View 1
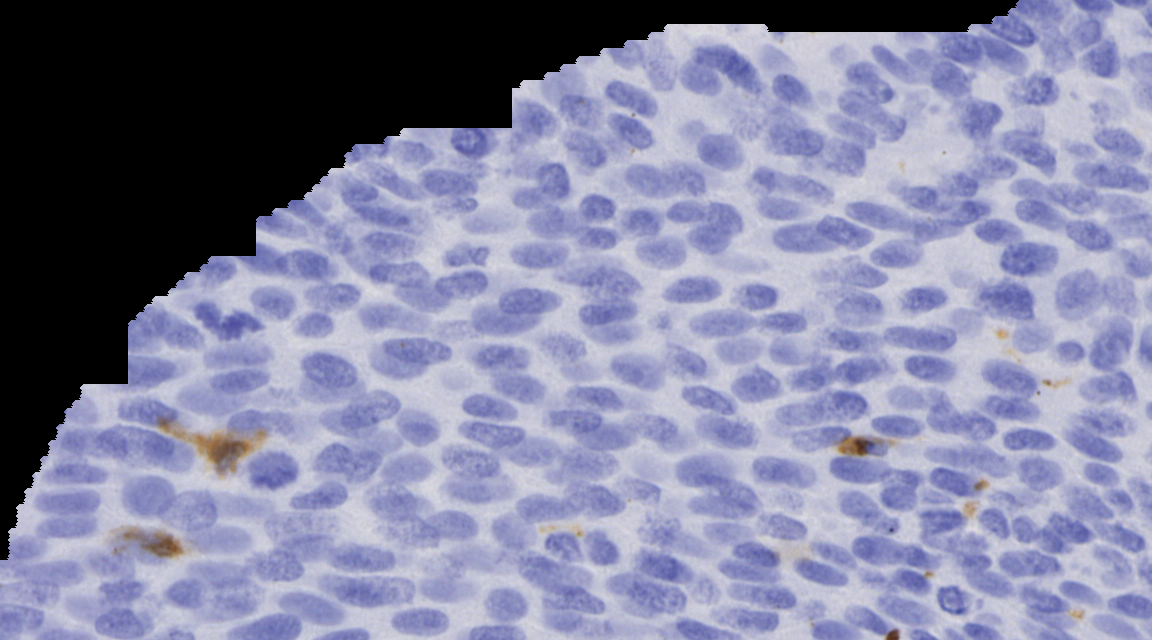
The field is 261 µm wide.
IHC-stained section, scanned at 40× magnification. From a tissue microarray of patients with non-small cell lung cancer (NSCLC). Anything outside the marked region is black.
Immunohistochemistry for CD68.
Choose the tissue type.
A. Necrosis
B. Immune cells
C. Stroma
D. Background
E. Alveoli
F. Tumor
F. Tumor
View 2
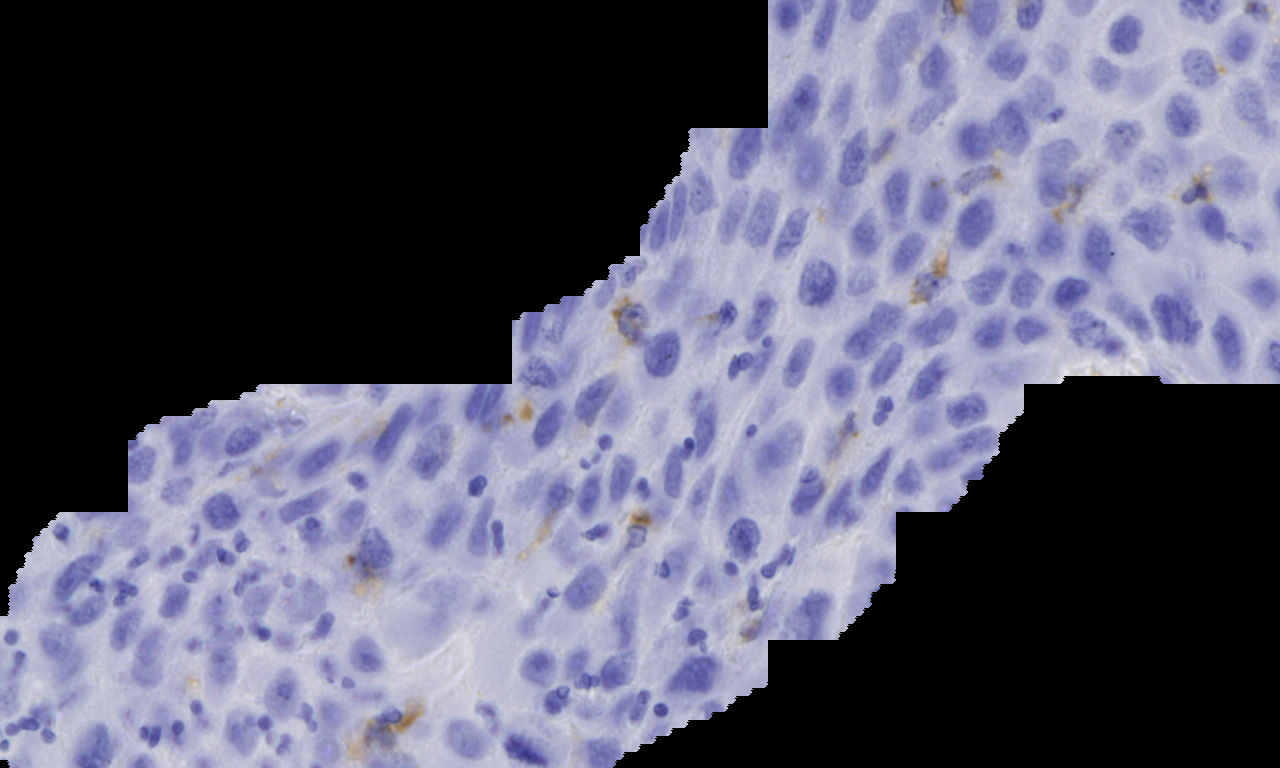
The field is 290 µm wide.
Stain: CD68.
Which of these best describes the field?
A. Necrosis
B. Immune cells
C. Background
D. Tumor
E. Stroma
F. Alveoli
D. Tumor